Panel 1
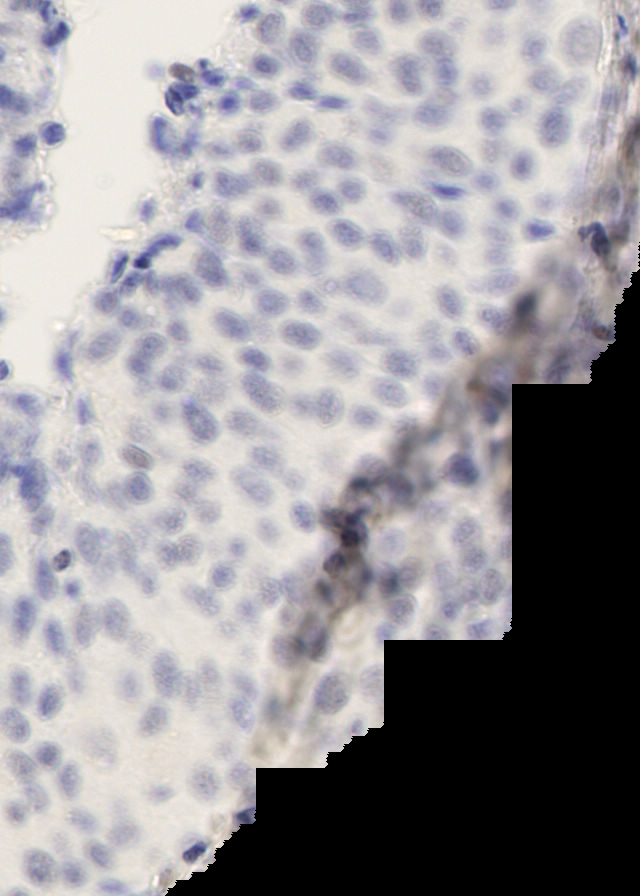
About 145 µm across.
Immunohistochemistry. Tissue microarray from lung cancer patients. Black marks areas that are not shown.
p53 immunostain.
Predominantly tumor tissue.
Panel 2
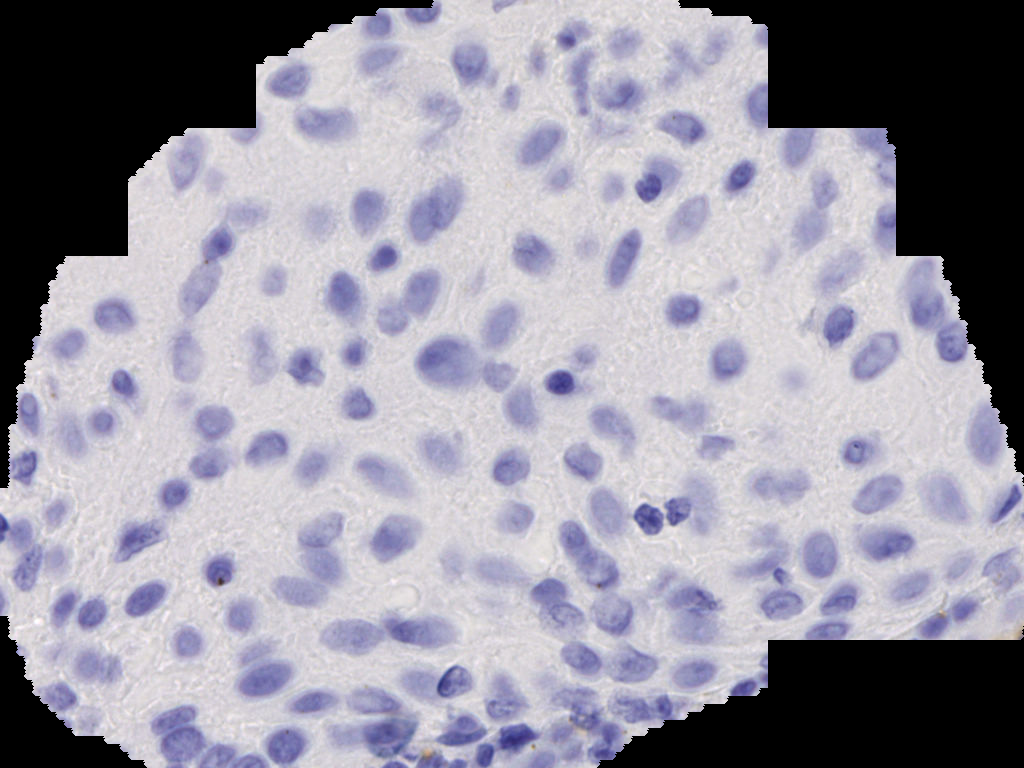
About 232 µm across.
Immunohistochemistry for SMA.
Tissue type: tumor tissue.
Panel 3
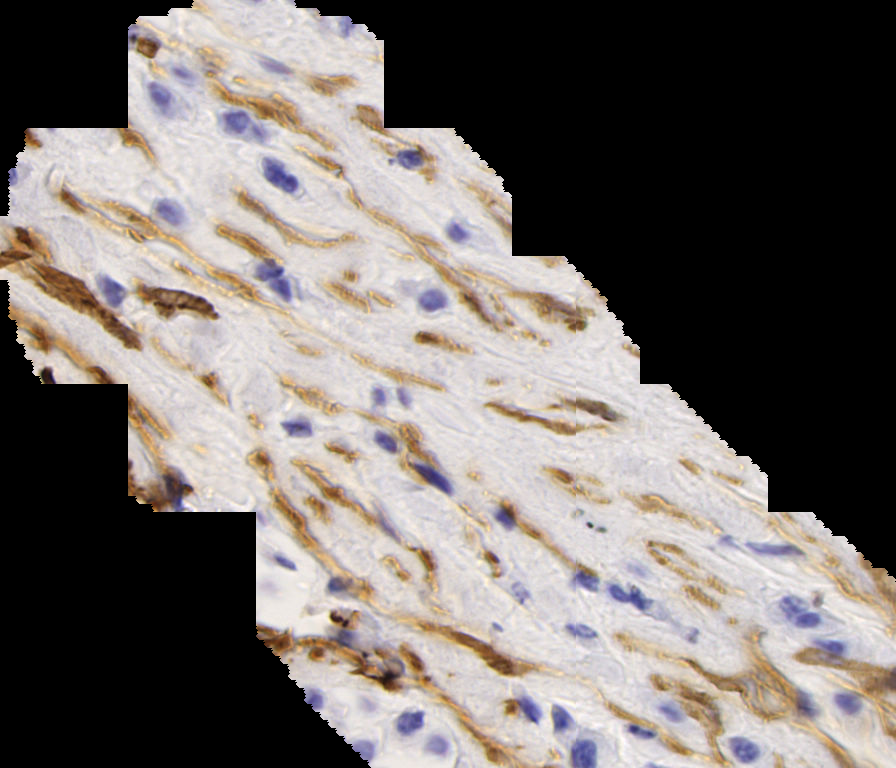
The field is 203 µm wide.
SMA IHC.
Tissue type: stroma.
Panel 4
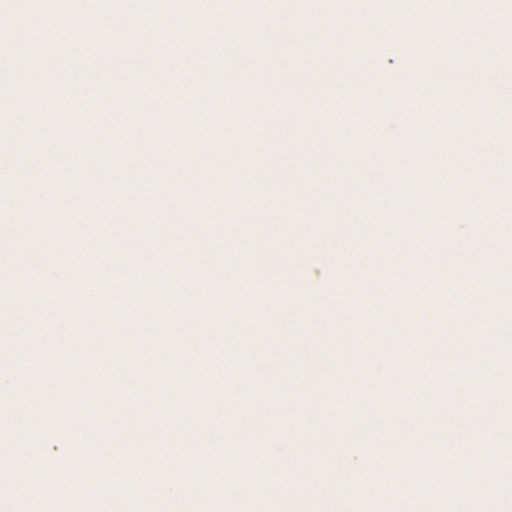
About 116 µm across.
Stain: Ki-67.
Tissue type: background.